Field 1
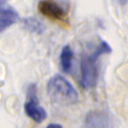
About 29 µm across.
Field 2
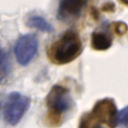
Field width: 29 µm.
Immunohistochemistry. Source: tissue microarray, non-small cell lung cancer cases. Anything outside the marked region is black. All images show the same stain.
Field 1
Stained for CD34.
The region was marked as alveolar tissue.
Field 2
The region was marked as alveolar tissue.